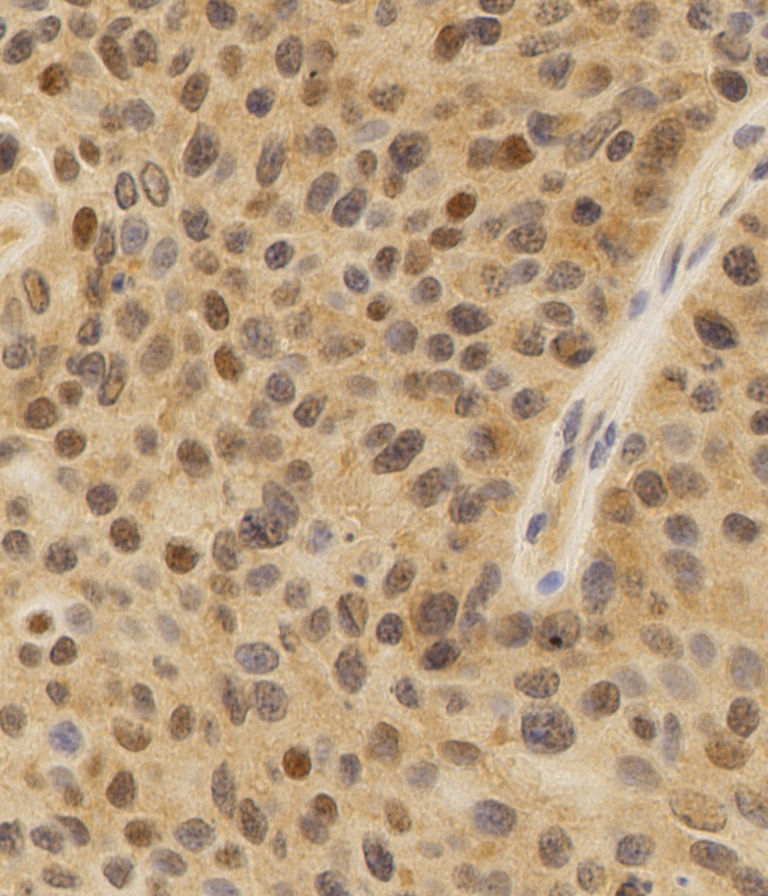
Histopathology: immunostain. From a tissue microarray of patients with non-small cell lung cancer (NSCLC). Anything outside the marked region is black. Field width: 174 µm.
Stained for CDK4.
The region was marked as tumor cells.